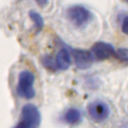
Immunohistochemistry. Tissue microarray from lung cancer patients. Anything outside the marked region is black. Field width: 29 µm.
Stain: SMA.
The region was marked as alveolar tissue.